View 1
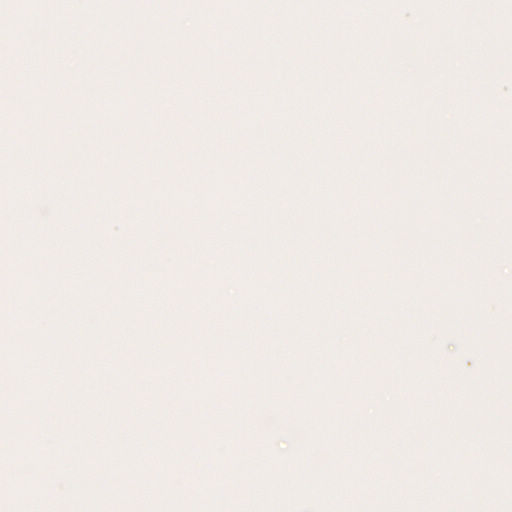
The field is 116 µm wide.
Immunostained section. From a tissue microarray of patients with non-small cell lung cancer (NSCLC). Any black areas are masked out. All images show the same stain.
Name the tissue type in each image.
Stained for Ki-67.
Background.
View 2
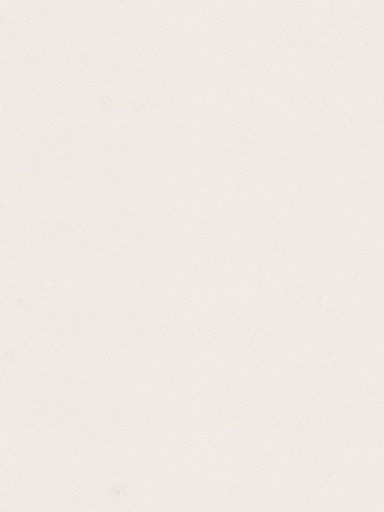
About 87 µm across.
Background.
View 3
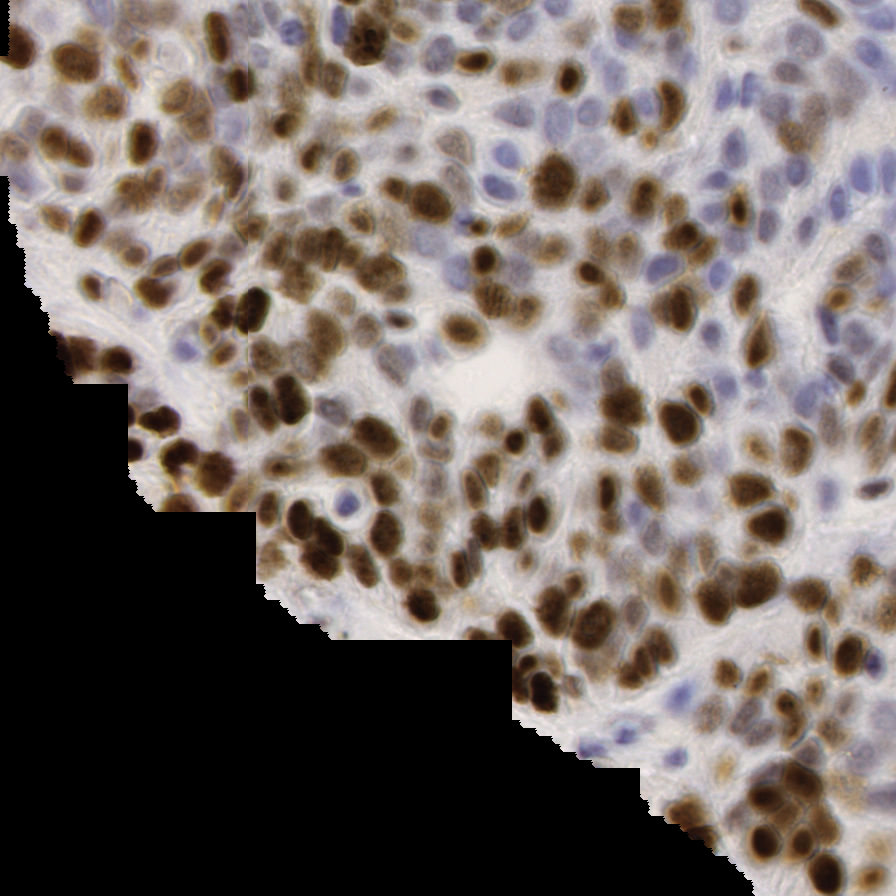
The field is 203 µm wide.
Tumor tissue.
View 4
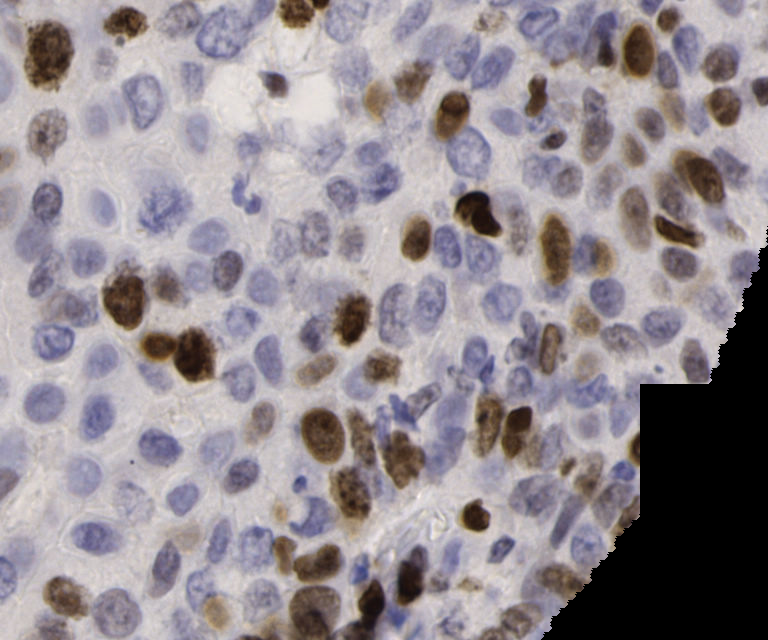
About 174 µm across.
Tumor tissue.